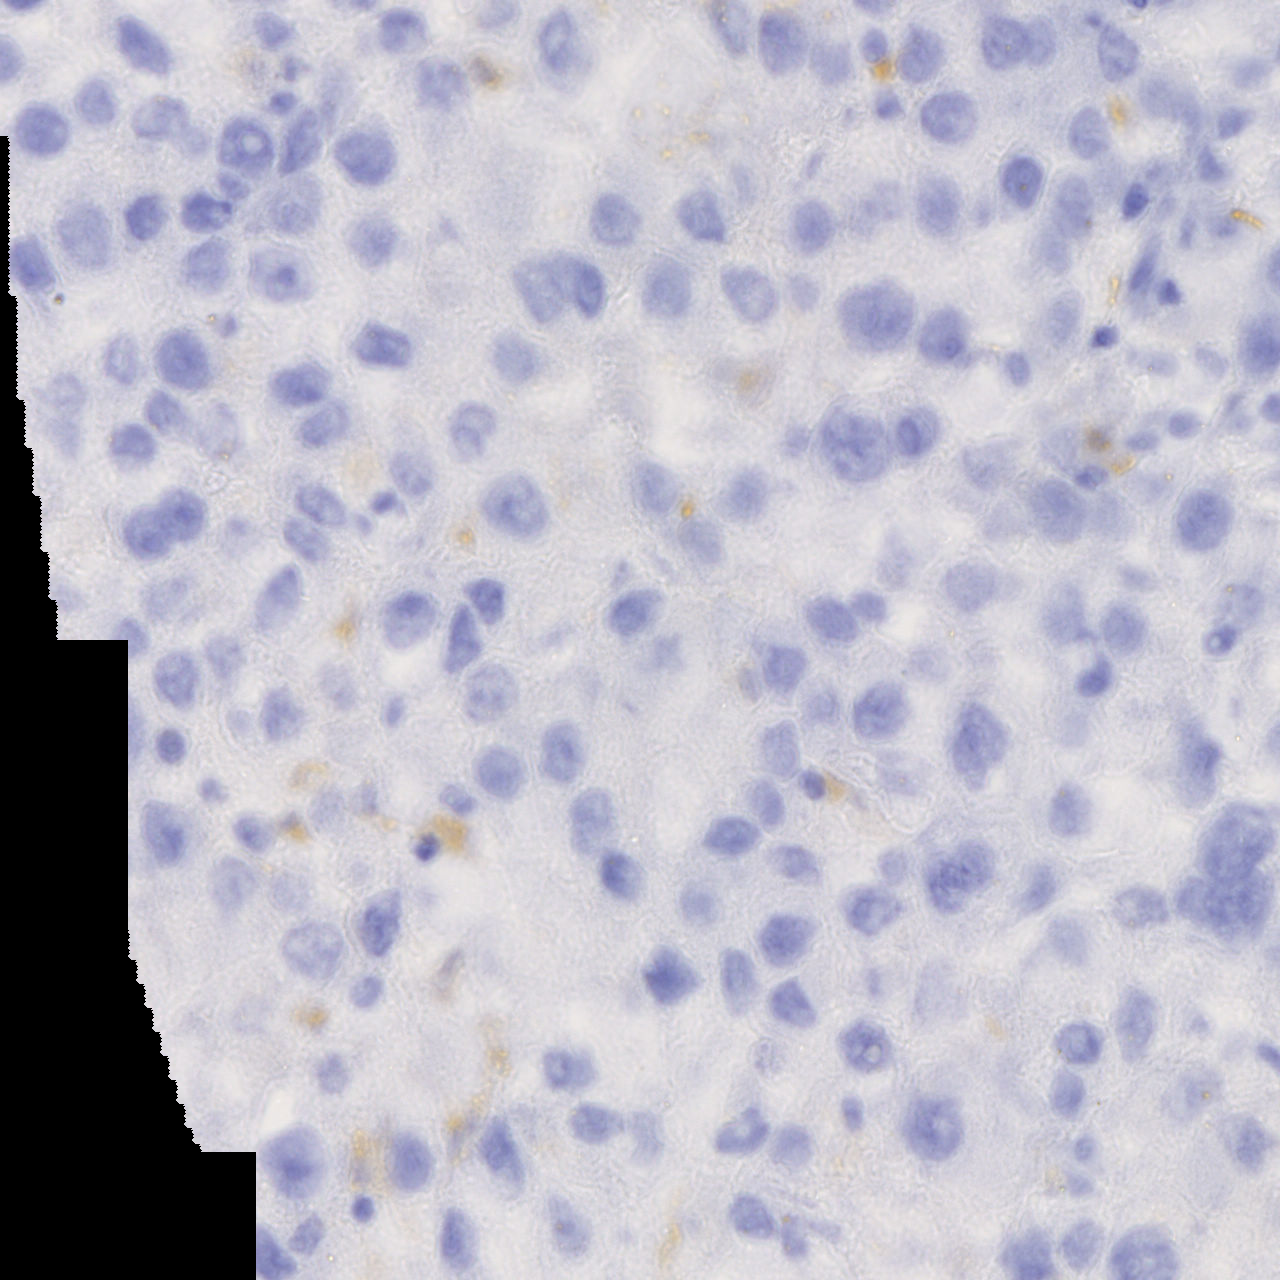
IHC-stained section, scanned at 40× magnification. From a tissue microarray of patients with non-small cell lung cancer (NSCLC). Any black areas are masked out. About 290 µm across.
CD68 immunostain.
The region was marked as tumor tissue.